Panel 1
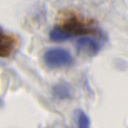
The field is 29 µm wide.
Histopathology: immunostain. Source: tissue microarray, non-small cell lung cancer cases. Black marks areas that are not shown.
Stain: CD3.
Alveoli.
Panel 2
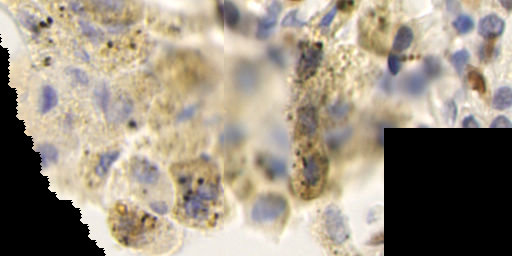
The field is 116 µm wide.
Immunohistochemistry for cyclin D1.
This field shows alveoli.
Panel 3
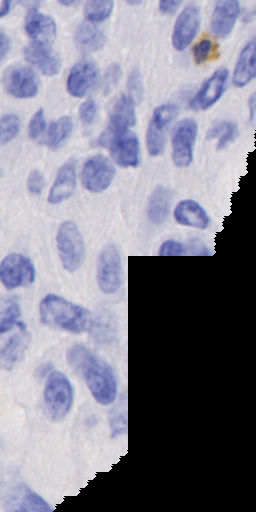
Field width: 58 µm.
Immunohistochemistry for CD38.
The field consists mainly of tumor cells.